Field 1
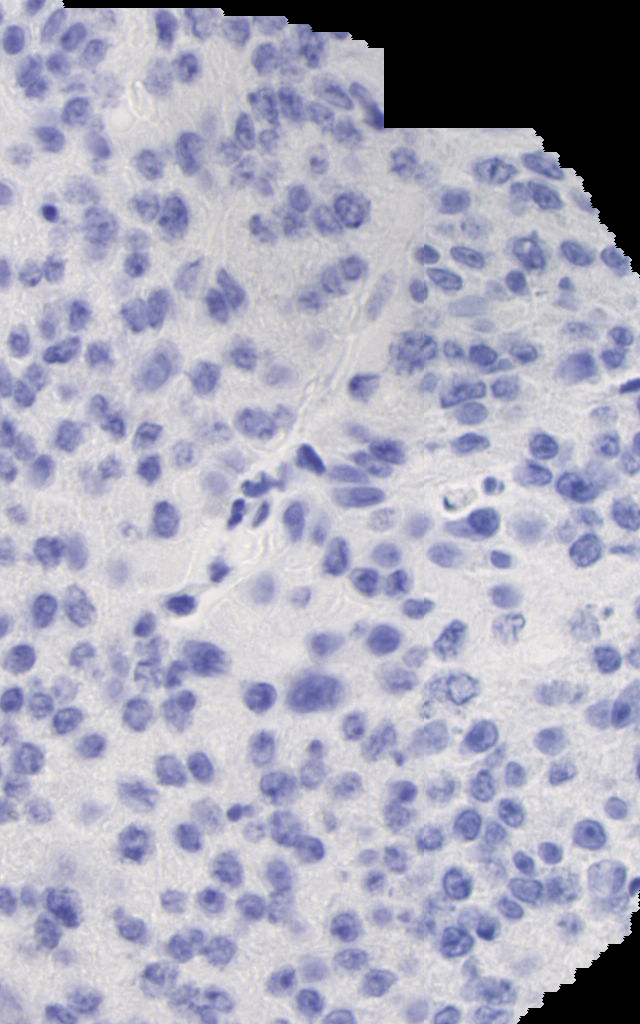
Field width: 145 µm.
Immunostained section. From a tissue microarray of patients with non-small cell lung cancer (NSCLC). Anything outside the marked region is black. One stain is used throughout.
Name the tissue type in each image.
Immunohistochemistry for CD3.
Tumor cells.
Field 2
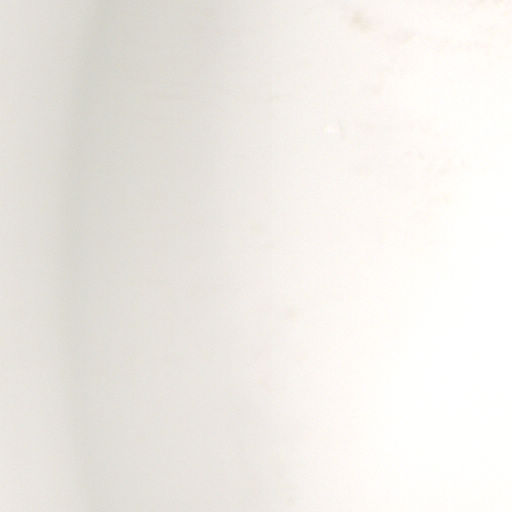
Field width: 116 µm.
Background.